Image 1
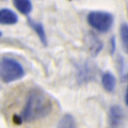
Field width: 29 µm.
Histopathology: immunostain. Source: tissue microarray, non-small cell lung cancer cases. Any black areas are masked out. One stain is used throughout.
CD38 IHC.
The region was marked as alveoli.
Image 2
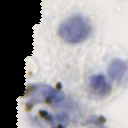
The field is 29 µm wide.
This field shows alveoli.
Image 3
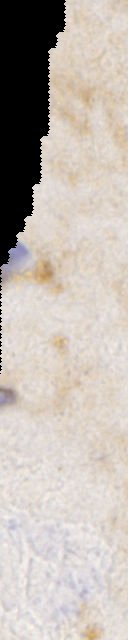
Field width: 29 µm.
The region was marked as necrotic tissue.